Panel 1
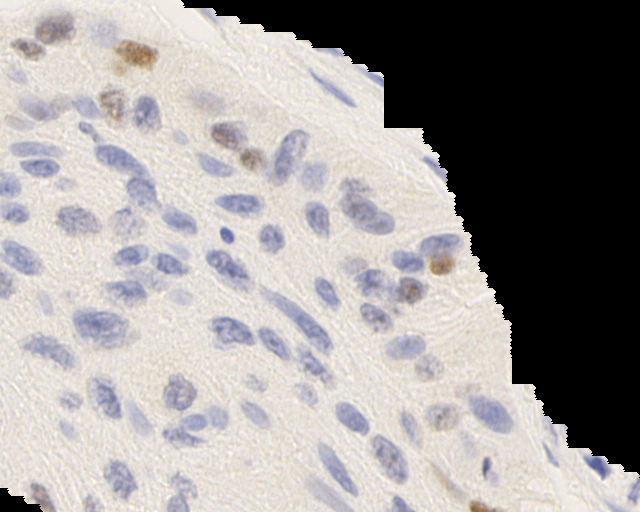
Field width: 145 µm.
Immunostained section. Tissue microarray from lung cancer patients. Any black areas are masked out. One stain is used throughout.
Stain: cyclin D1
Tissue: tumor
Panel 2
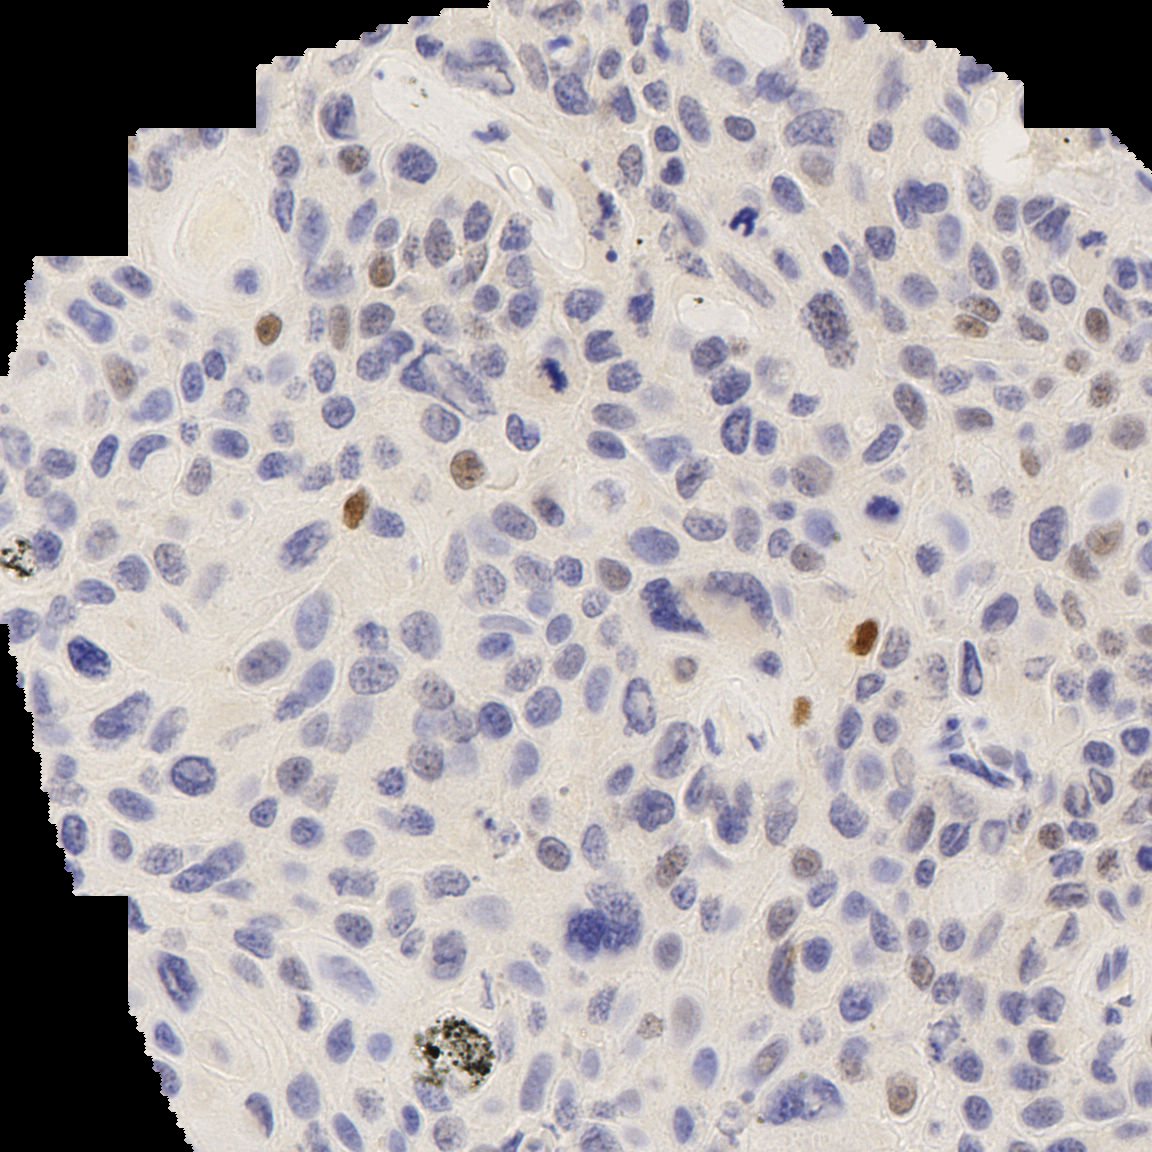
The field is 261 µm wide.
Tissue: tumor